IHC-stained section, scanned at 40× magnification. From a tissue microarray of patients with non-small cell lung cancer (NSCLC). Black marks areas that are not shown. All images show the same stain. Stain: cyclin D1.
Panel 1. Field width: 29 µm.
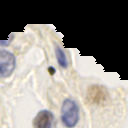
The region was marked as alveoli.
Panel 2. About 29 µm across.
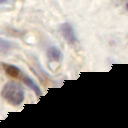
The field consists mainly of alveoli.
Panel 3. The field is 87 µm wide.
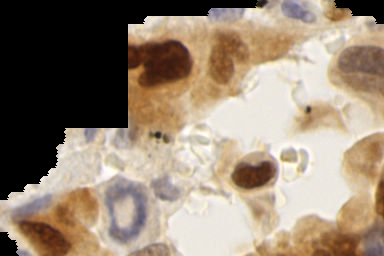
Predominantly tumor.
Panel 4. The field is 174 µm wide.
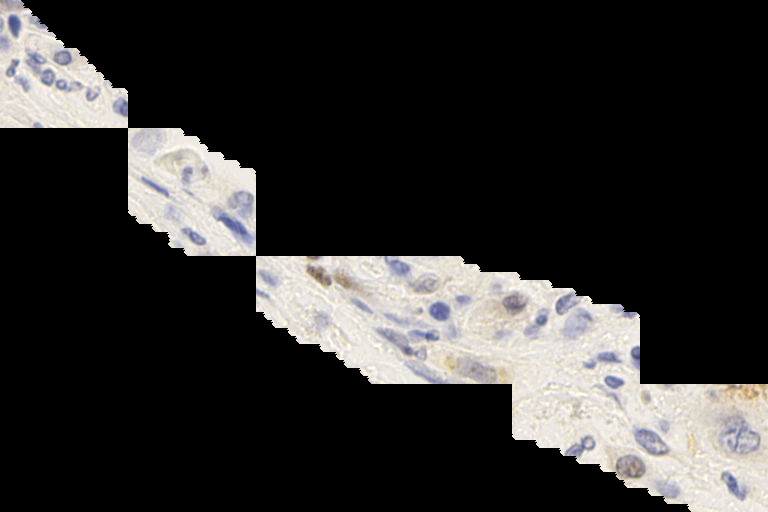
Tissue type: stromal tissue.
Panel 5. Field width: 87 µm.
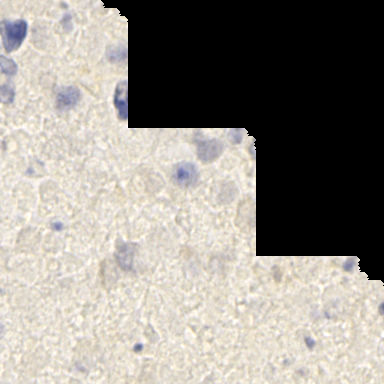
The field consists mainly of necrosis.
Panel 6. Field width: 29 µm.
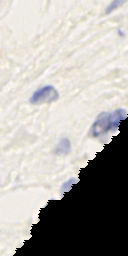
The field consists mainly of stromal tissue.